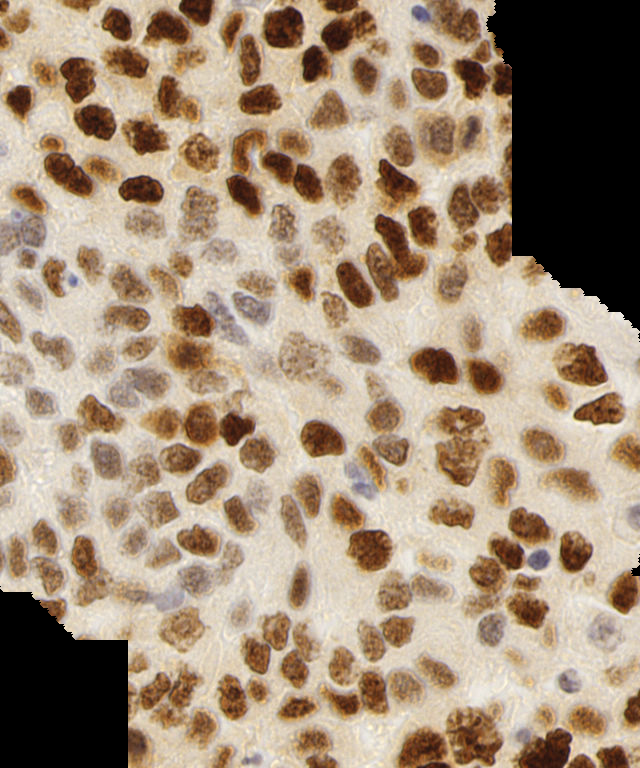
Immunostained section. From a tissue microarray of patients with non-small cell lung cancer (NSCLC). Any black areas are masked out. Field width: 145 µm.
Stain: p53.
Tissue type: tumor tissue.